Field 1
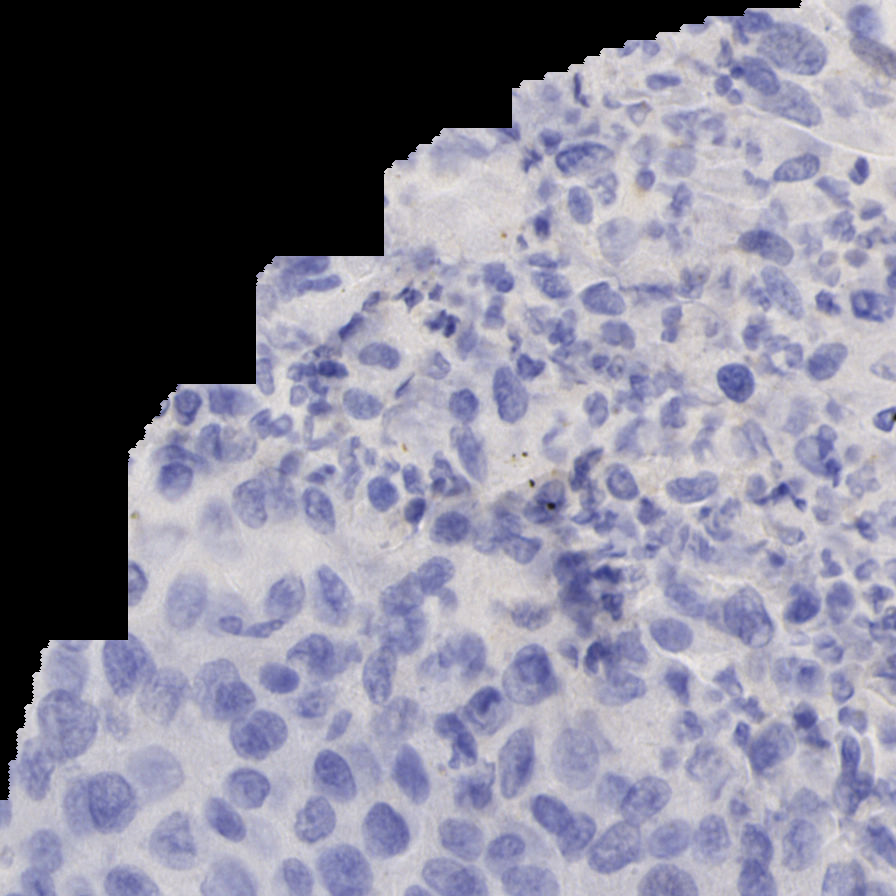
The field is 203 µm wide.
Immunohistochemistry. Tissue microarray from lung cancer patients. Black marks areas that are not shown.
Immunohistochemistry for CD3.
This field shows tumor cells.
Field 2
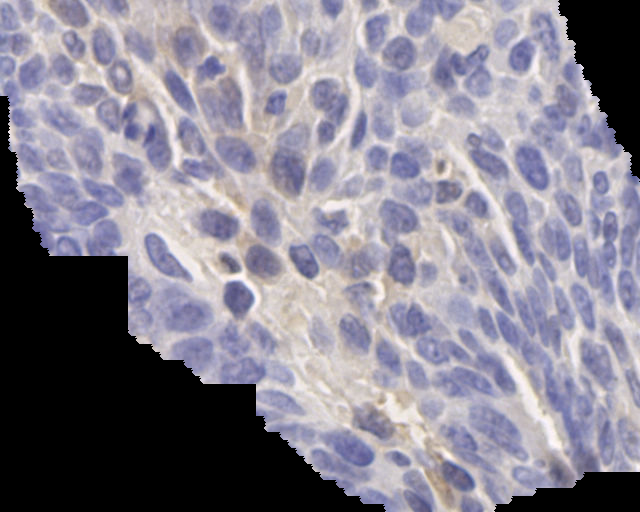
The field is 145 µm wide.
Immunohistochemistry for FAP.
The field consists mainly of tumor cells.
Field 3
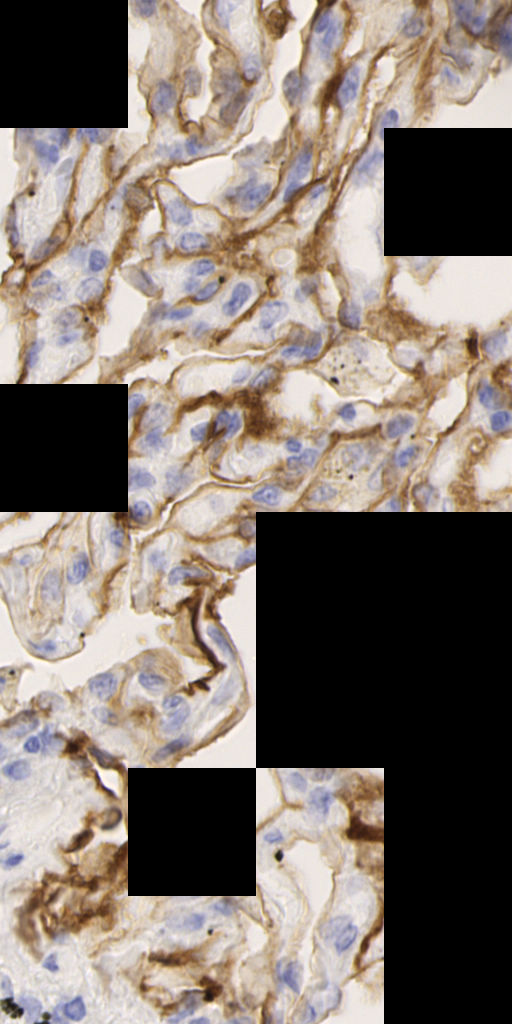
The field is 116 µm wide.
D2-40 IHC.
Alveolar tissue.
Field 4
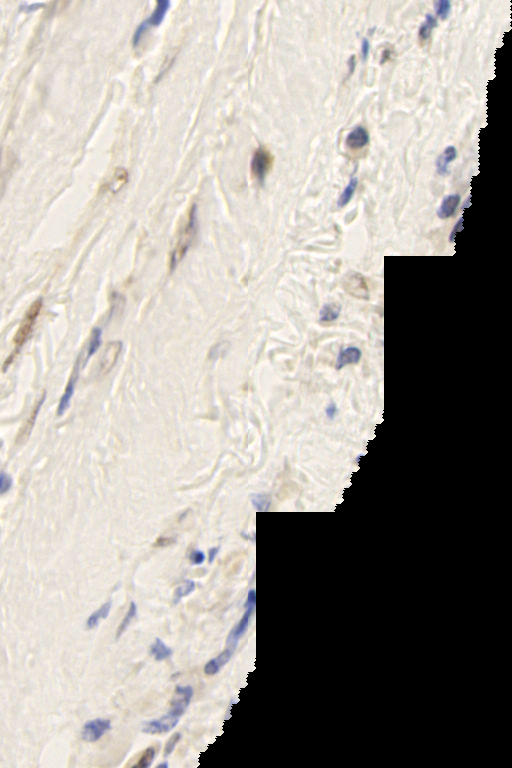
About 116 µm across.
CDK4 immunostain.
The region was marked as stroma.
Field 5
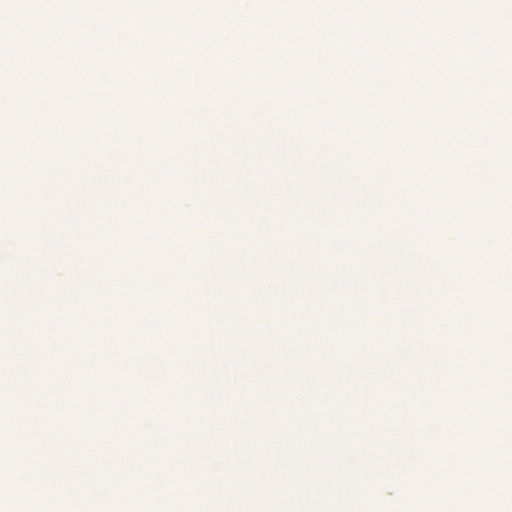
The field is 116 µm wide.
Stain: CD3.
Background.
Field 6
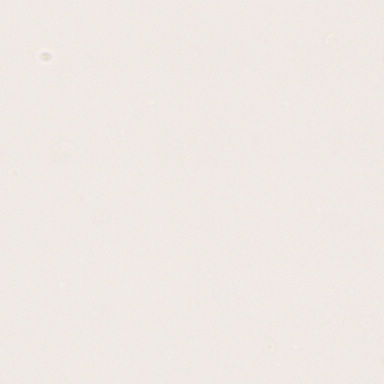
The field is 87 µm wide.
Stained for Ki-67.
Background.